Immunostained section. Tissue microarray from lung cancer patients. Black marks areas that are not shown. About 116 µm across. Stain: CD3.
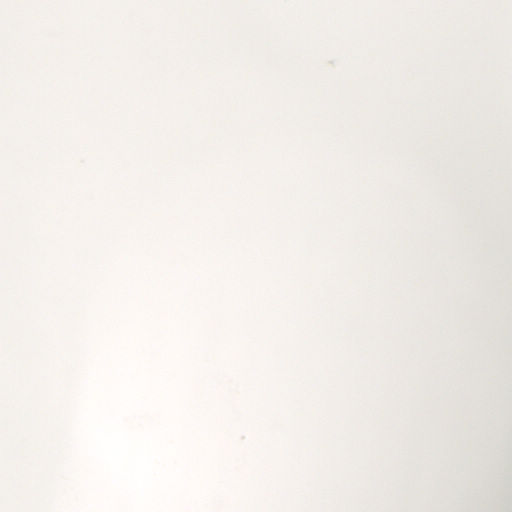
Background.